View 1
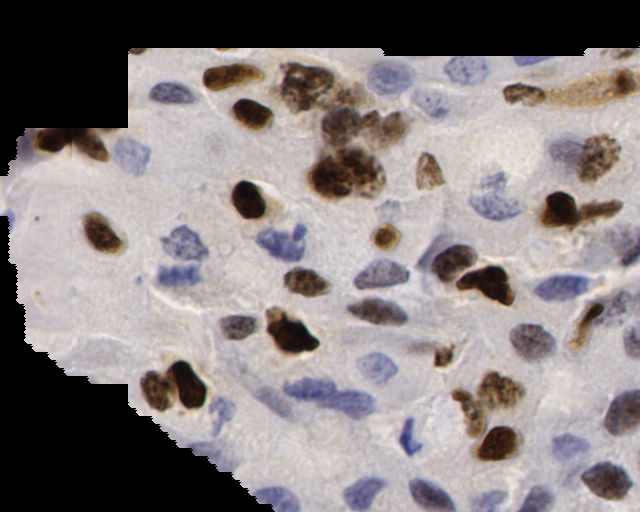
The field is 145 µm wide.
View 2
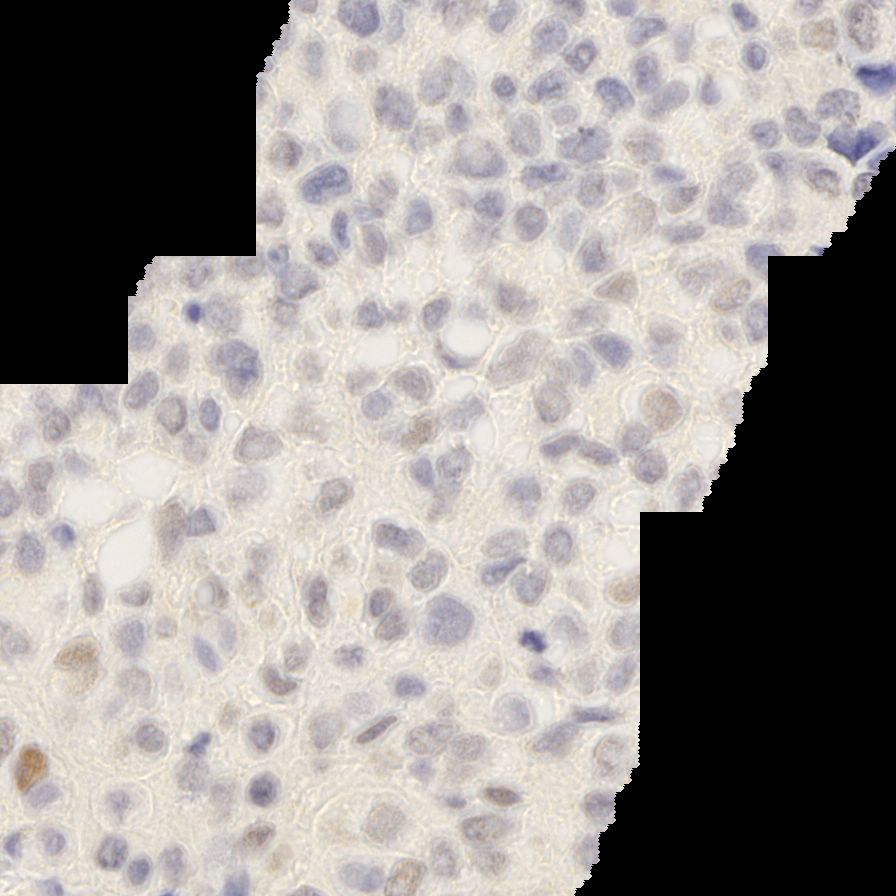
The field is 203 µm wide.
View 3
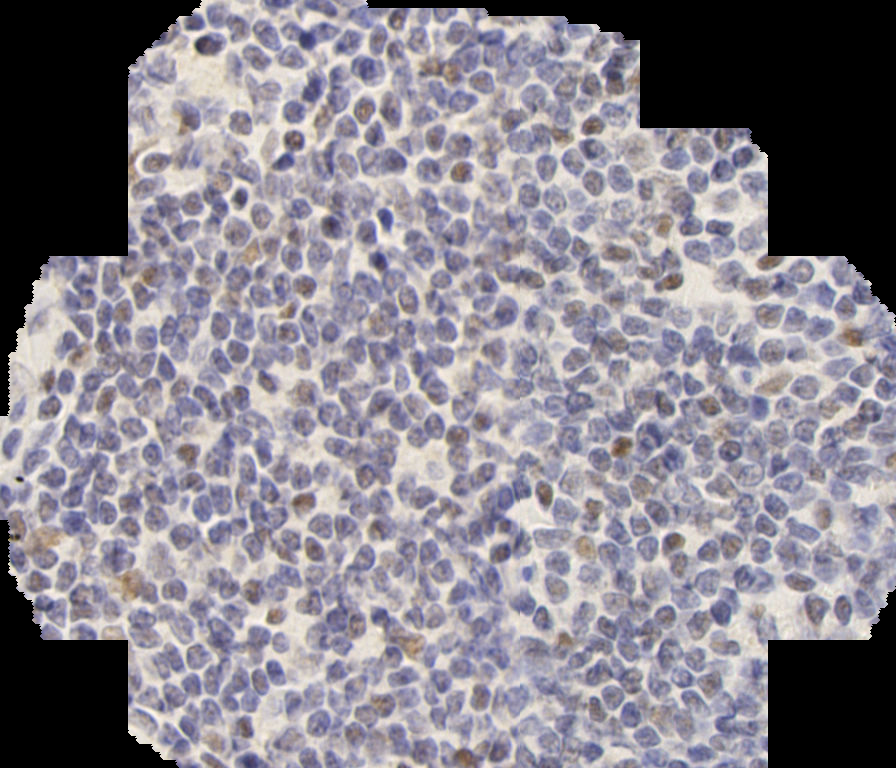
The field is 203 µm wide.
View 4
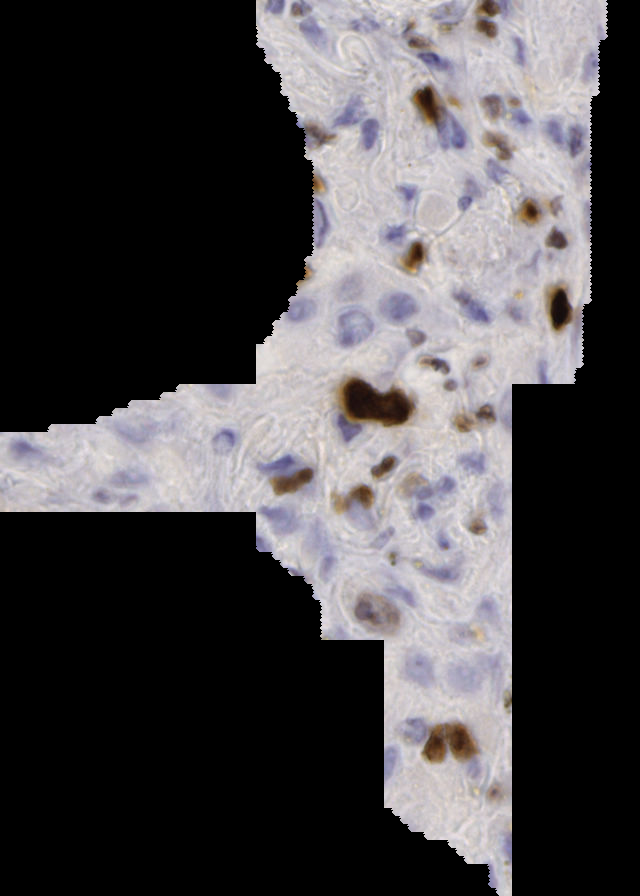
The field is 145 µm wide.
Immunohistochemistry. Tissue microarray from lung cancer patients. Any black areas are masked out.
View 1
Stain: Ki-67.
The region was marked as tumor tissue.
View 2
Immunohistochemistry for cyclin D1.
This field shows tumor tissue.
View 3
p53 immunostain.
The field consists mainly of immune cells.
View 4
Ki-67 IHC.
The field consists mainly of stromal tissue.